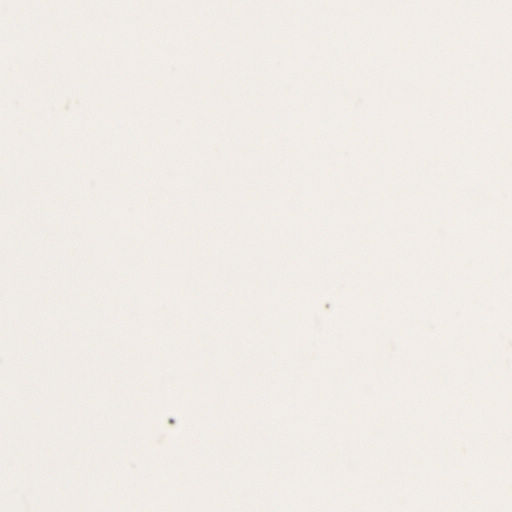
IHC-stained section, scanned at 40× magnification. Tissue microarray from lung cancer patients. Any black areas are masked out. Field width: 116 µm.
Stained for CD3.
Labeled "background".